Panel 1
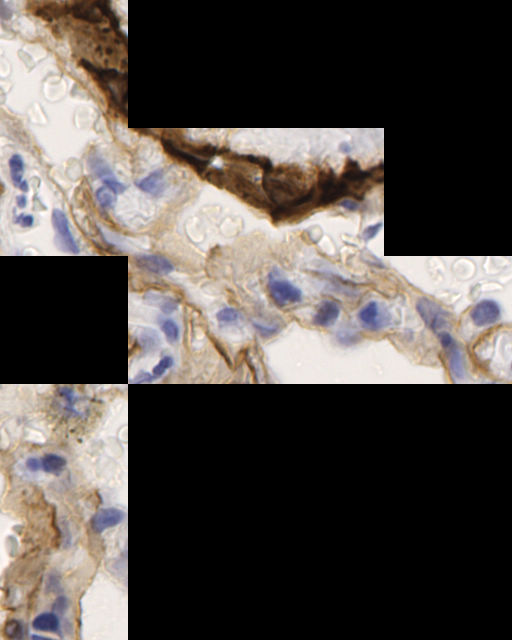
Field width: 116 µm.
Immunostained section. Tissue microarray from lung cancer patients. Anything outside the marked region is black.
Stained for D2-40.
Alveolar tissue.
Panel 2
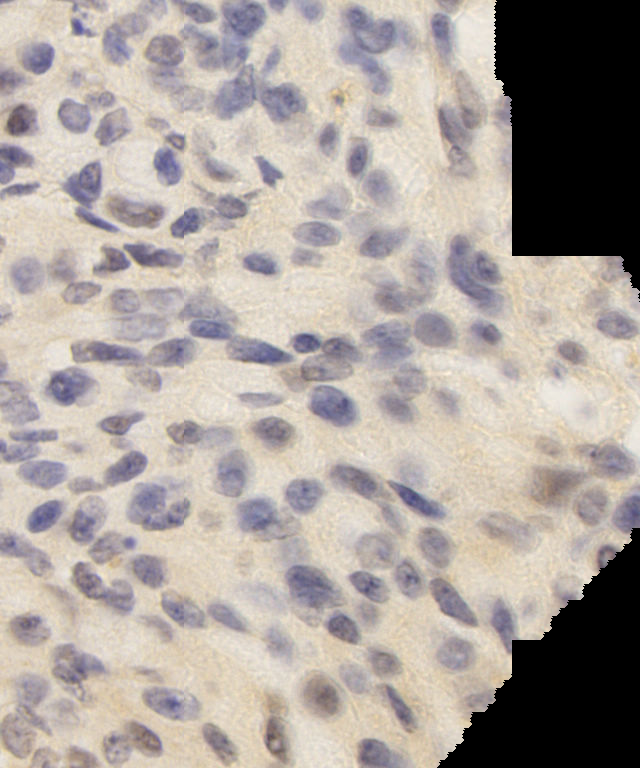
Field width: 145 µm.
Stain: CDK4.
Tissue type: tumor cells.
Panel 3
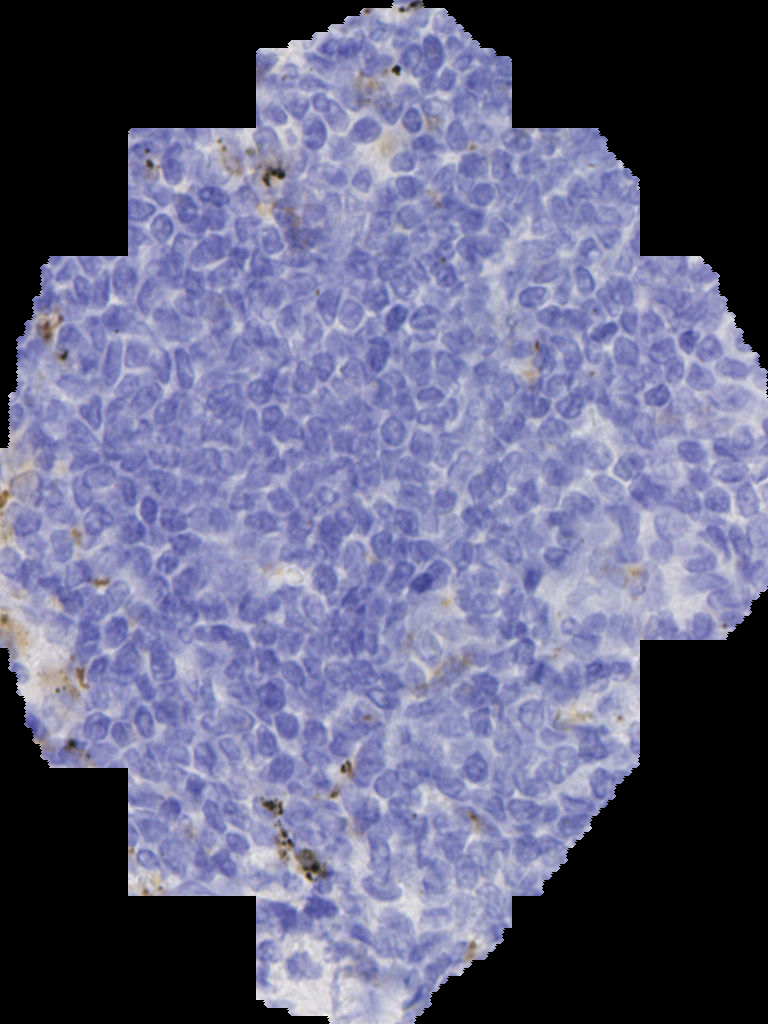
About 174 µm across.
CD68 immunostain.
Tissue type: immune cells.
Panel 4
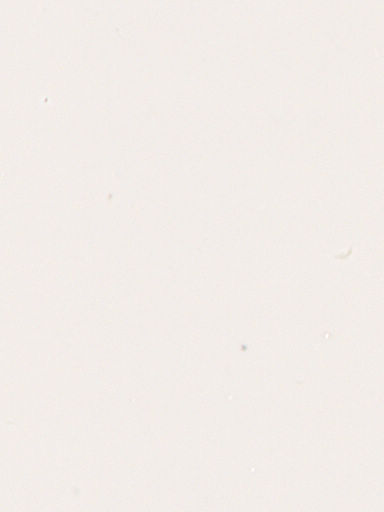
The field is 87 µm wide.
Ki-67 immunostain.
Background.